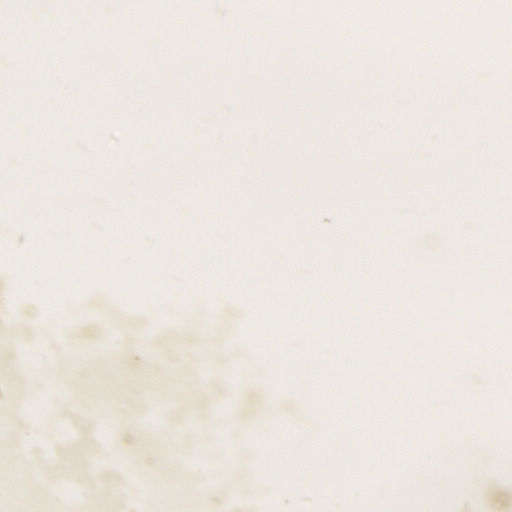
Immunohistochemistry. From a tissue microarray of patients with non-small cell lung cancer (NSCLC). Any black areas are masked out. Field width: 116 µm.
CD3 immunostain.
Labeled "background".